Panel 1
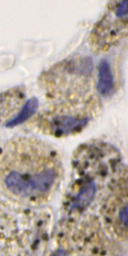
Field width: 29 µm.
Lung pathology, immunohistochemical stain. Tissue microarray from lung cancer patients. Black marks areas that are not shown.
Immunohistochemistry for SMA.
Predominantly alveolar tissue.
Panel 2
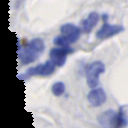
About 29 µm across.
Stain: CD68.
The field consists mainly of alveolar tissue.